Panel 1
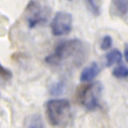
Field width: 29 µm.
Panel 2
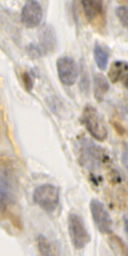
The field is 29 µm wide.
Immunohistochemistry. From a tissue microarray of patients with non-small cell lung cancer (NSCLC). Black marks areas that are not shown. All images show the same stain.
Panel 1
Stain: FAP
Tissue: alveoli
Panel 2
Tissue: alveoli